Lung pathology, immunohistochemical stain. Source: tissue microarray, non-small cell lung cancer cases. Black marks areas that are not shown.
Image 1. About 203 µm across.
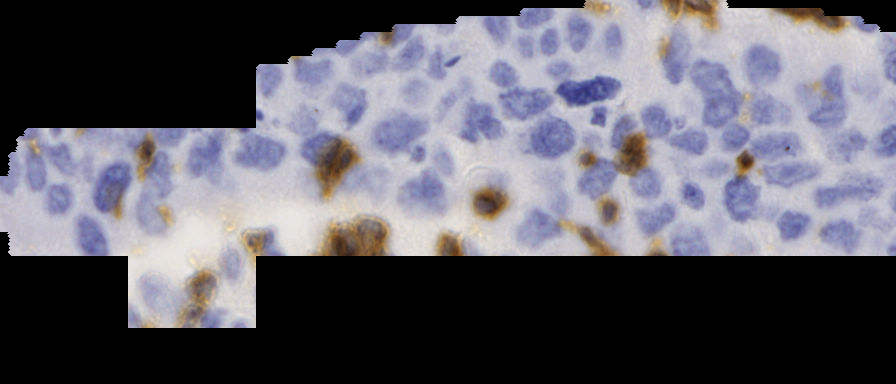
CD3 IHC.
Tissue type: tumor tissue.
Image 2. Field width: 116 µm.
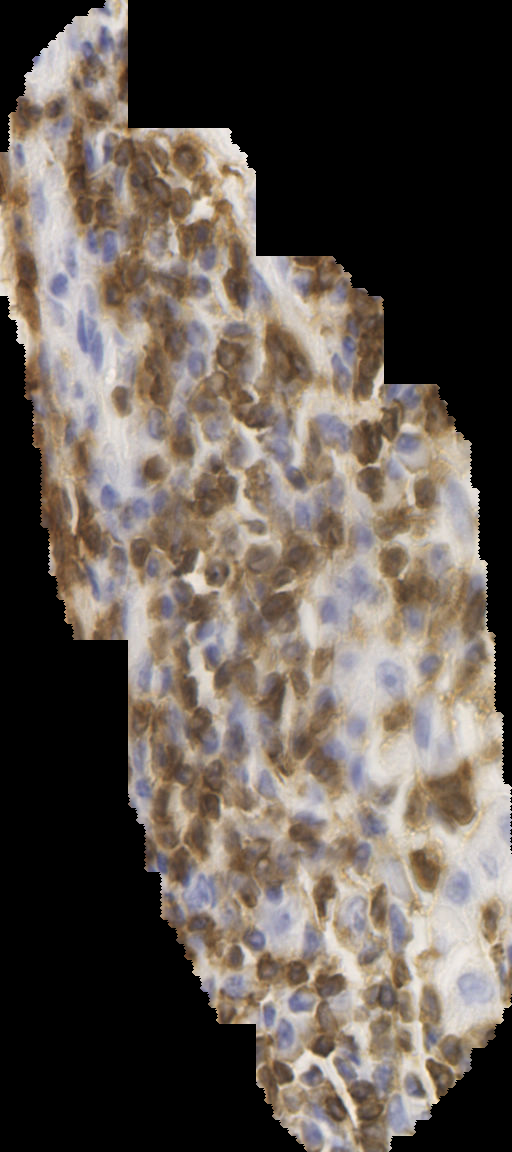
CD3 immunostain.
The field consists mainly of immune cells.
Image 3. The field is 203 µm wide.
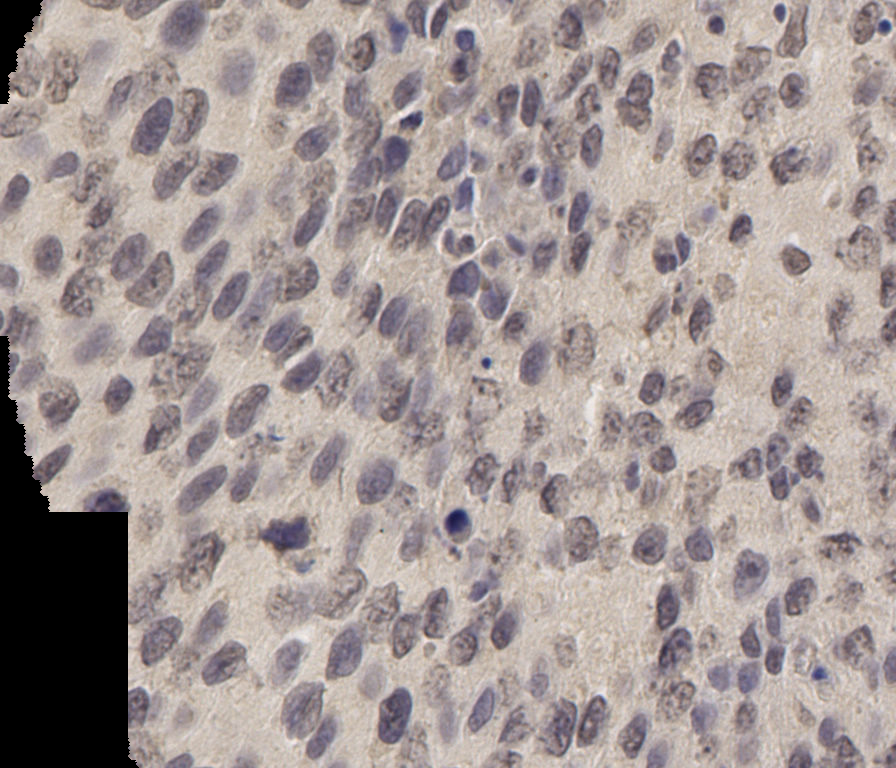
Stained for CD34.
The field consists mainly of tumor tissue.